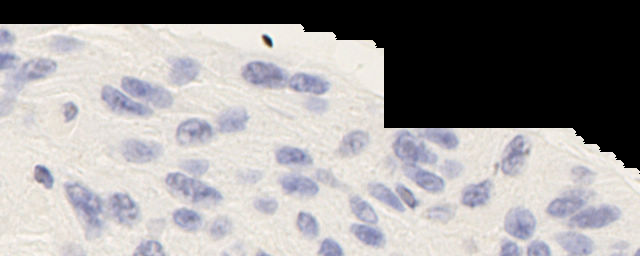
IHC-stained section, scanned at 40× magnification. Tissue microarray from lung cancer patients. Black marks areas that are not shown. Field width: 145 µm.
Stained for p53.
{"tissue": "tumor"}